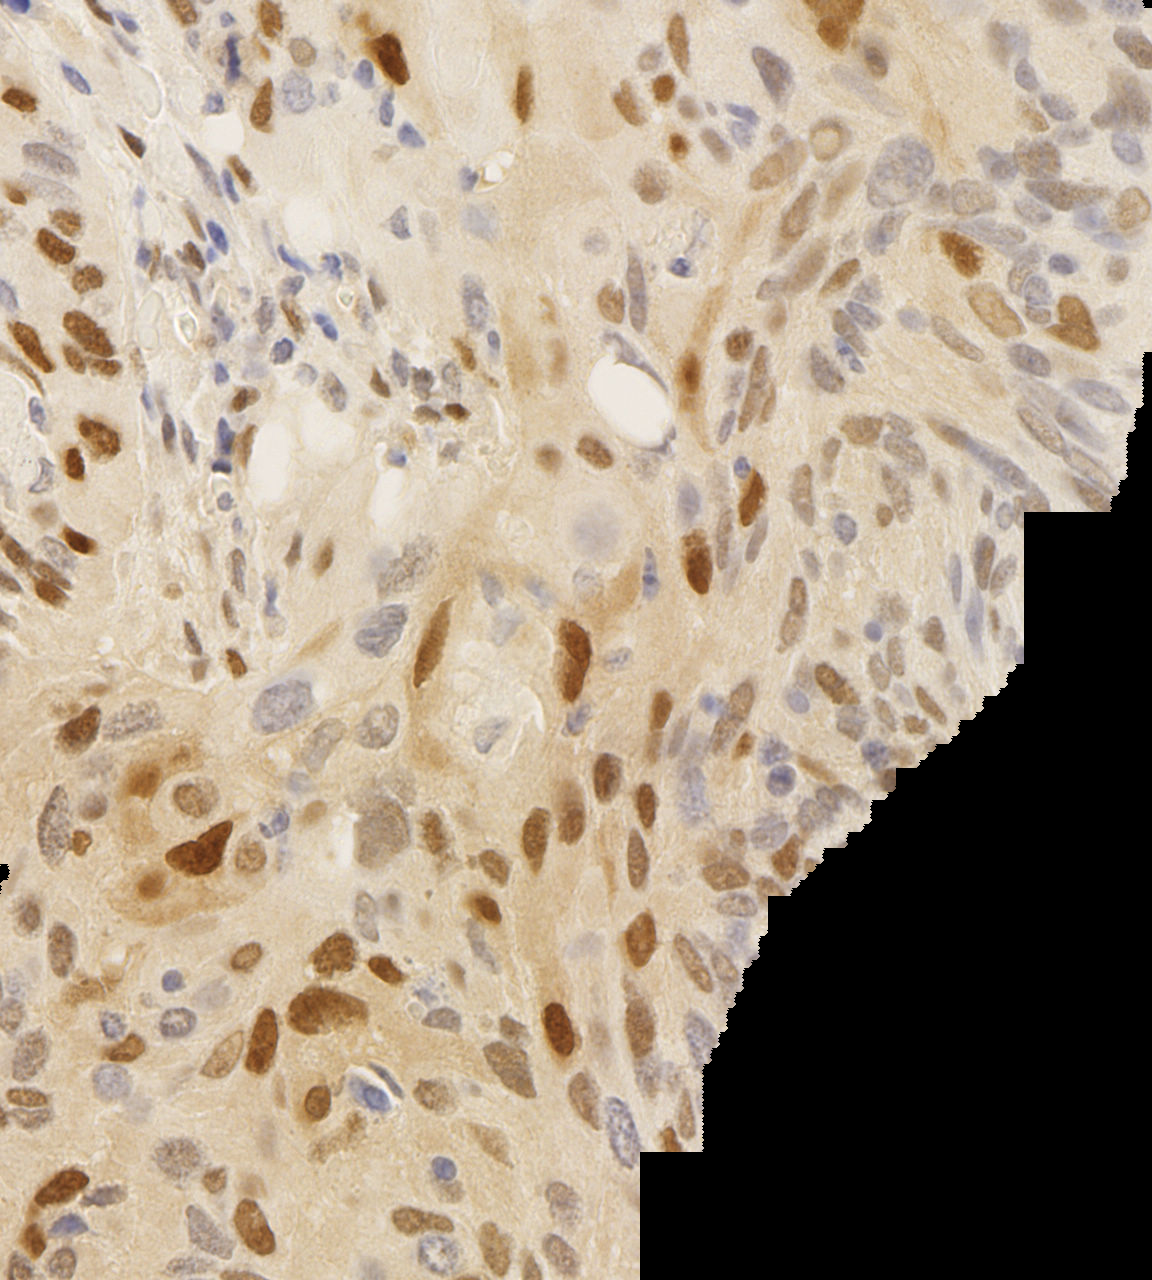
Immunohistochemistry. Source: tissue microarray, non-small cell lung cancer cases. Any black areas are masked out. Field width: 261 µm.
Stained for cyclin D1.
Tumor cells.